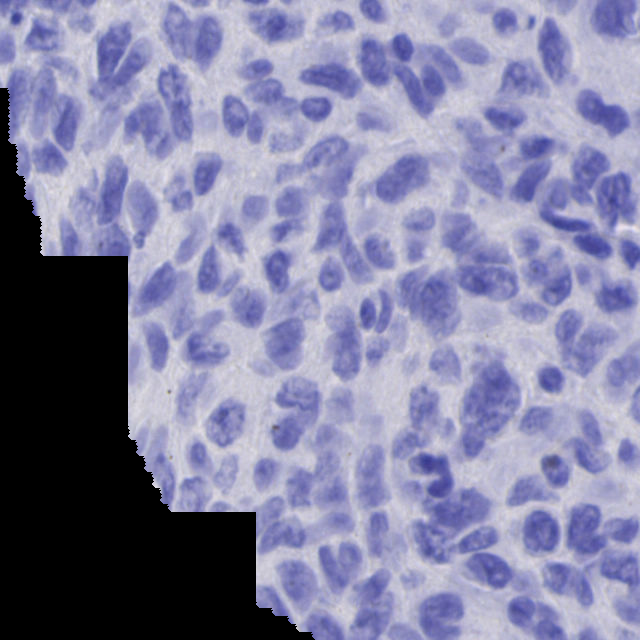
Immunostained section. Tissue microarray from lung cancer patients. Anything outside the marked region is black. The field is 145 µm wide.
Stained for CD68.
{"tissue": "tumor"}